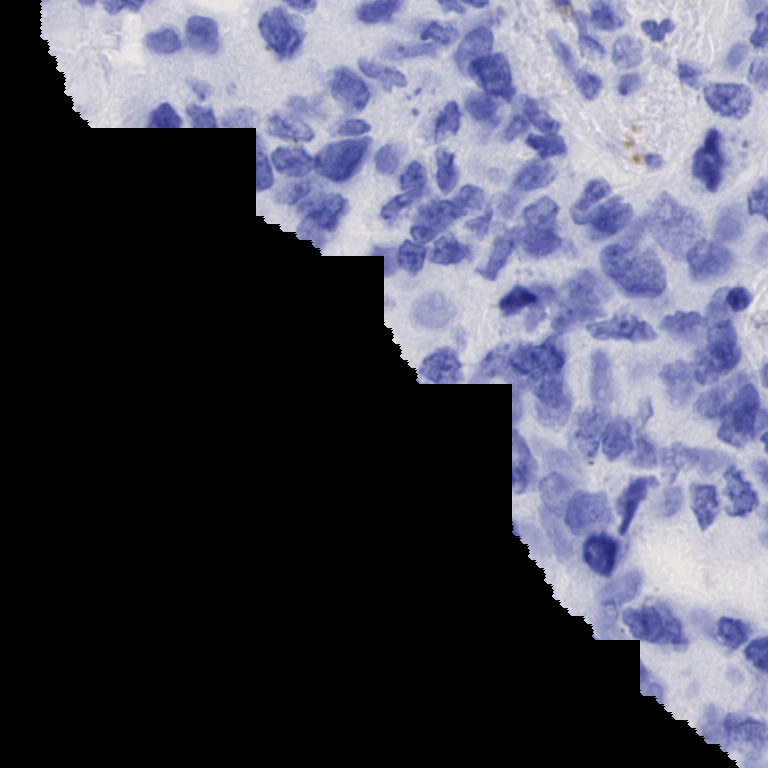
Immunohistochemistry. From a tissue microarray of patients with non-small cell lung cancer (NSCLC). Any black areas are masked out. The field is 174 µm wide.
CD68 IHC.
This field shows tumor cells.